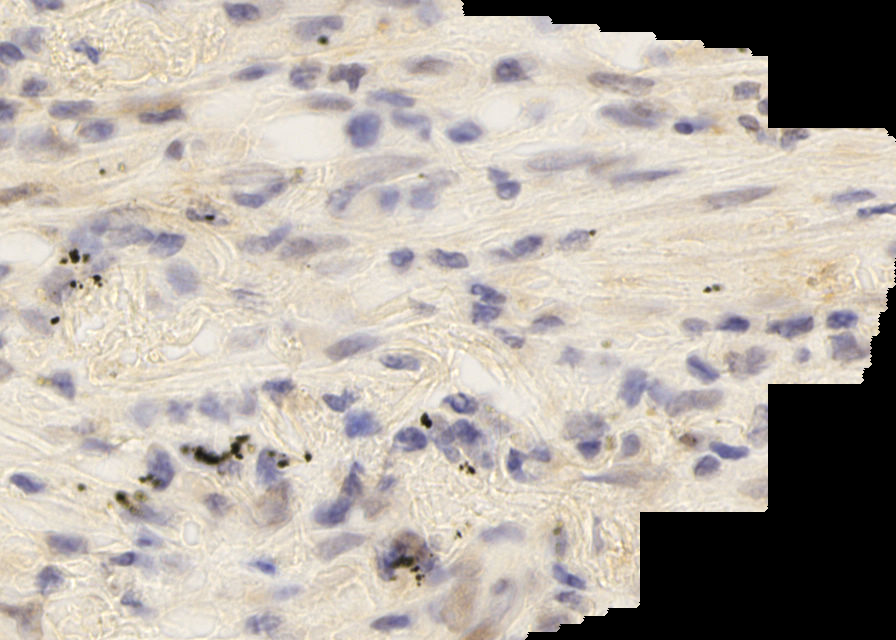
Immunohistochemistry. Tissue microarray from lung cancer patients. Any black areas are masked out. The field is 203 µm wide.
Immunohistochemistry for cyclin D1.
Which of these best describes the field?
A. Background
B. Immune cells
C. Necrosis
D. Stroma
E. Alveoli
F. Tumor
D. Stroma